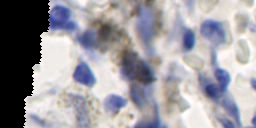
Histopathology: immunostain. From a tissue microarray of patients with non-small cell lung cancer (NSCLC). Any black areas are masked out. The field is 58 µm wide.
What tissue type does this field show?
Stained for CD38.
Alveoli.